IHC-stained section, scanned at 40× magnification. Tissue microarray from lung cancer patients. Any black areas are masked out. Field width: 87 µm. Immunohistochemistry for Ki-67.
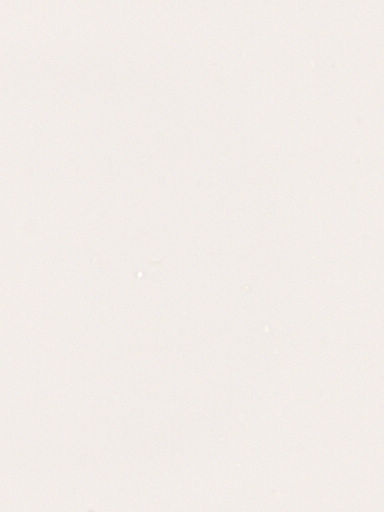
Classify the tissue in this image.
Background.